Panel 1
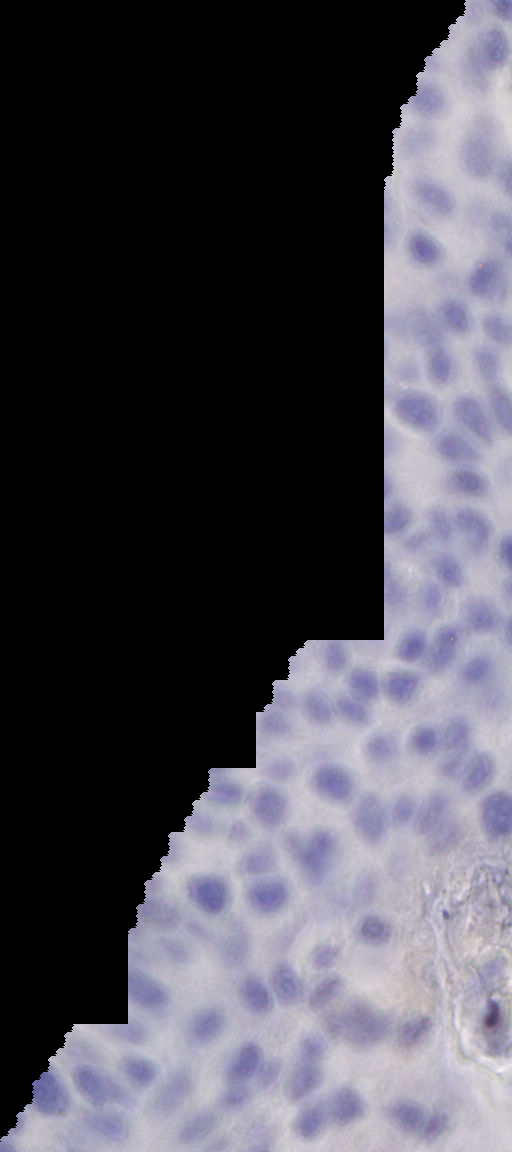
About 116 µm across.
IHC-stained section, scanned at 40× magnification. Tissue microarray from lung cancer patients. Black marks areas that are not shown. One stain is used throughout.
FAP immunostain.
Tissue type: tumor cells.
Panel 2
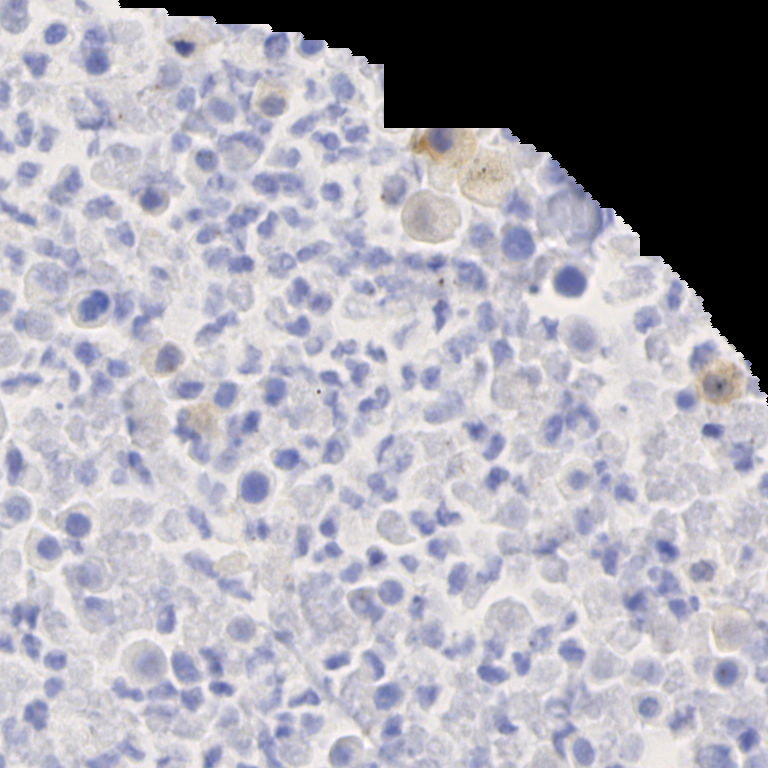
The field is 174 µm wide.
The field consists mainly of tumor cells.